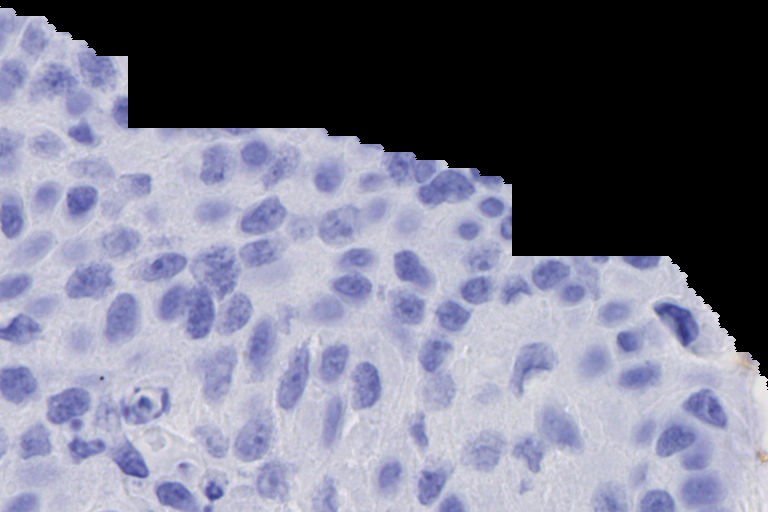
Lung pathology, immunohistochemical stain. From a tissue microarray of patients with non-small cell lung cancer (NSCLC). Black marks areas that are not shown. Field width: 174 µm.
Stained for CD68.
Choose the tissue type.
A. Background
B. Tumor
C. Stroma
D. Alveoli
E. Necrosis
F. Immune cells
B. Tumor